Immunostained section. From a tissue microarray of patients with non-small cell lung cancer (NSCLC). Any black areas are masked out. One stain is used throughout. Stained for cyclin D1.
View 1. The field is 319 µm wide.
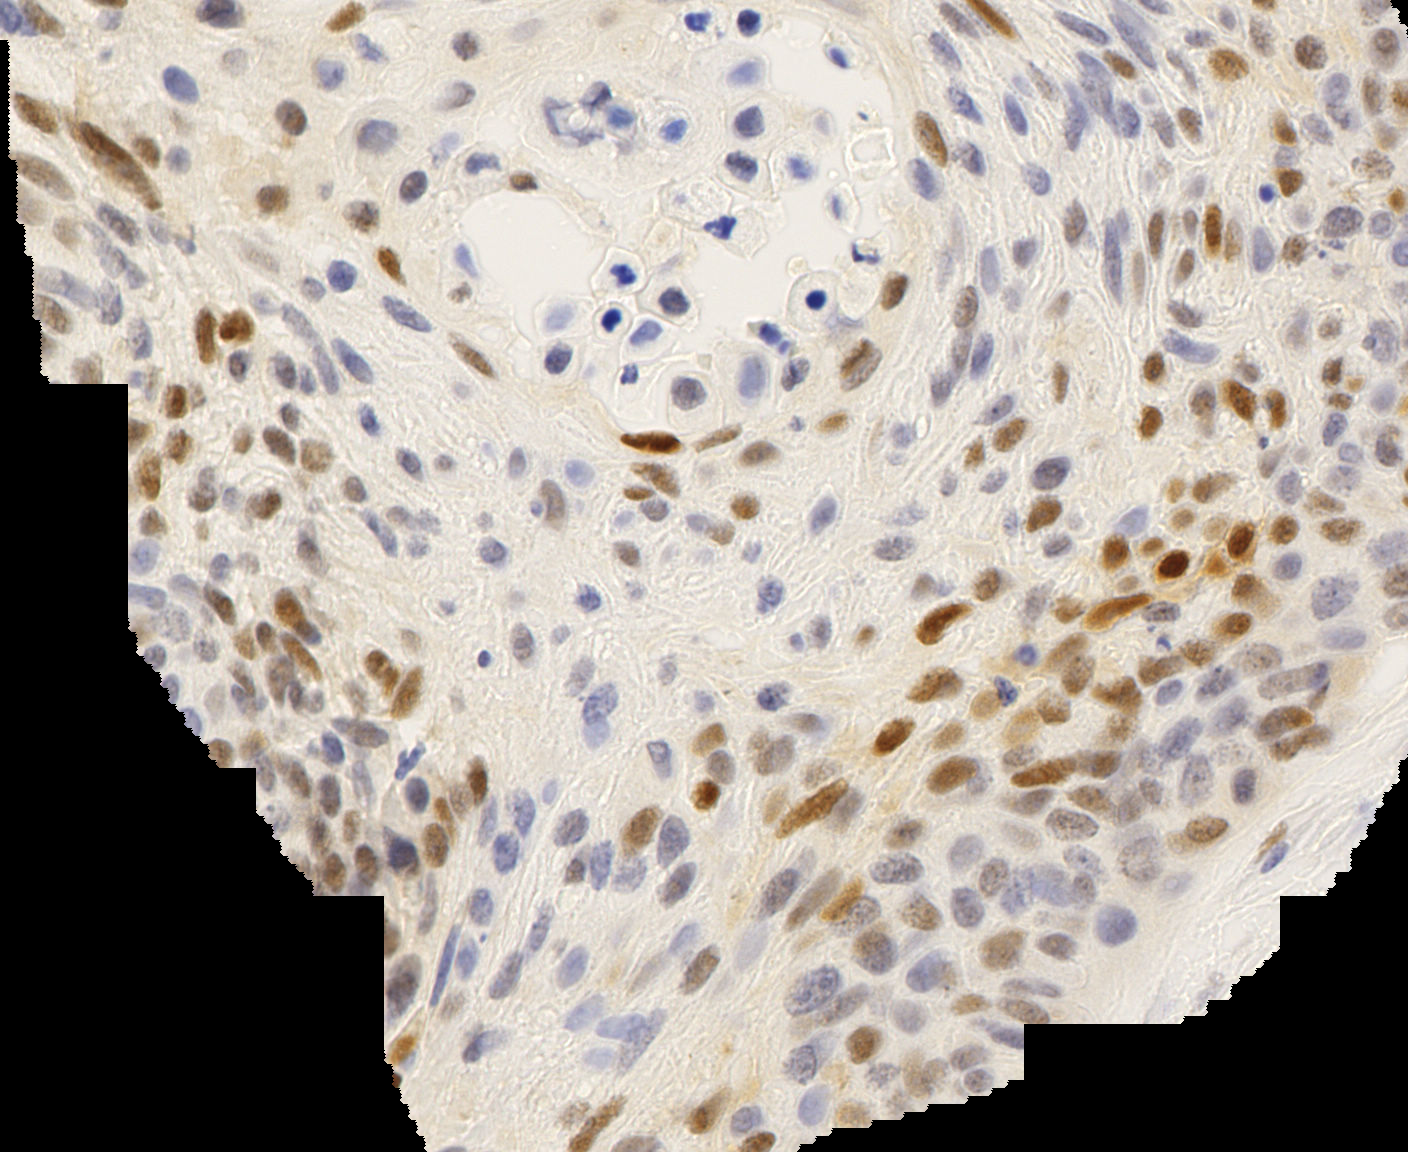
The field consists mainly of tumor cells.
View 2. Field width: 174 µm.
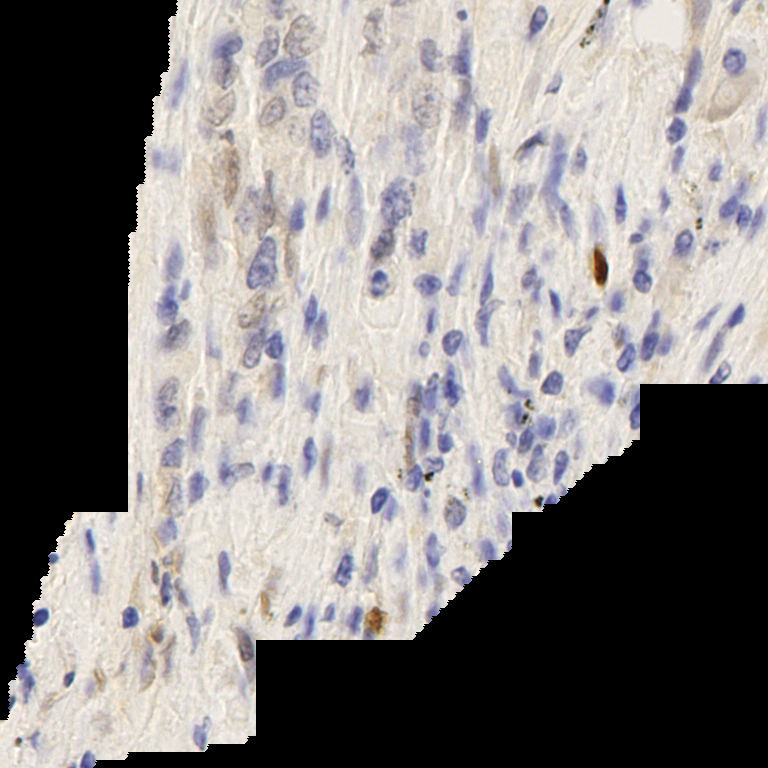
This field shows stroma.